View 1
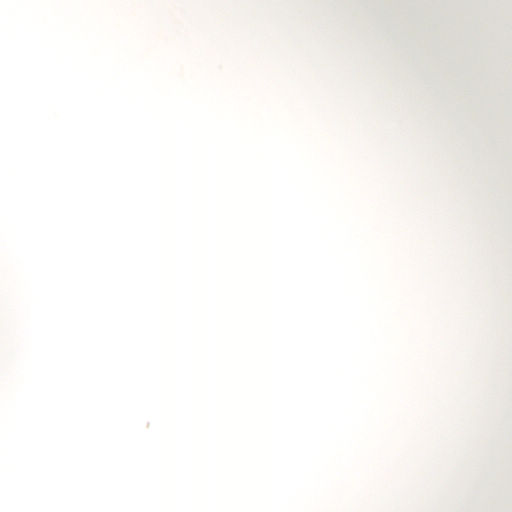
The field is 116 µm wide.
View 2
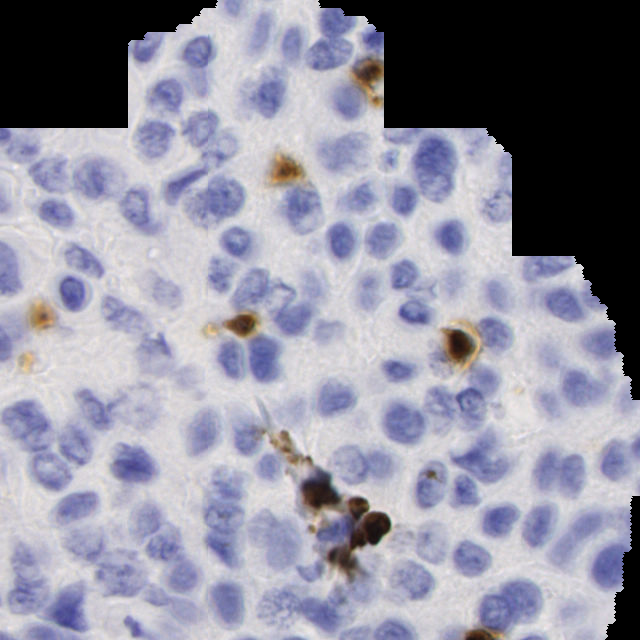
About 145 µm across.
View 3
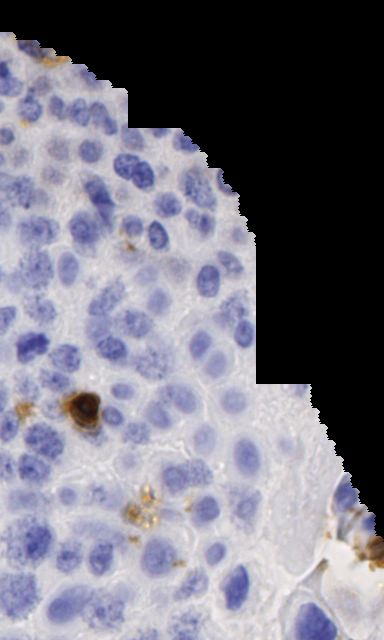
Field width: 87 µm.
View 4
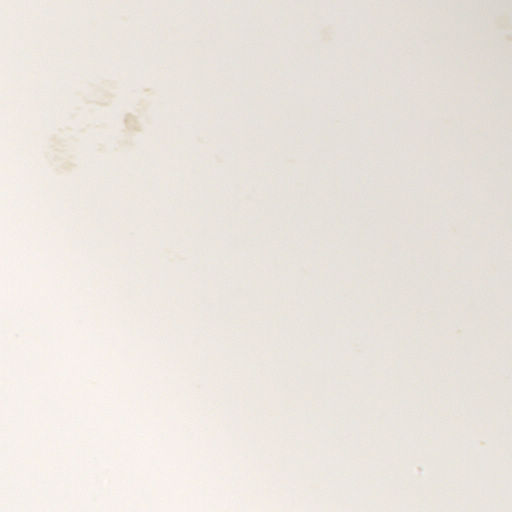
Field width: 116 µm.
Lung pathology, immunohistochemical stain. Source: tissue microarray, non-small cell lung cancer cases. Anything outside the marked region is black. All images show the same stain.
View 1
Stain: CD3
Tissue: background
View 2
Tissue: tumor
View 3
Tissue: tumor
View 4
Tissue: background